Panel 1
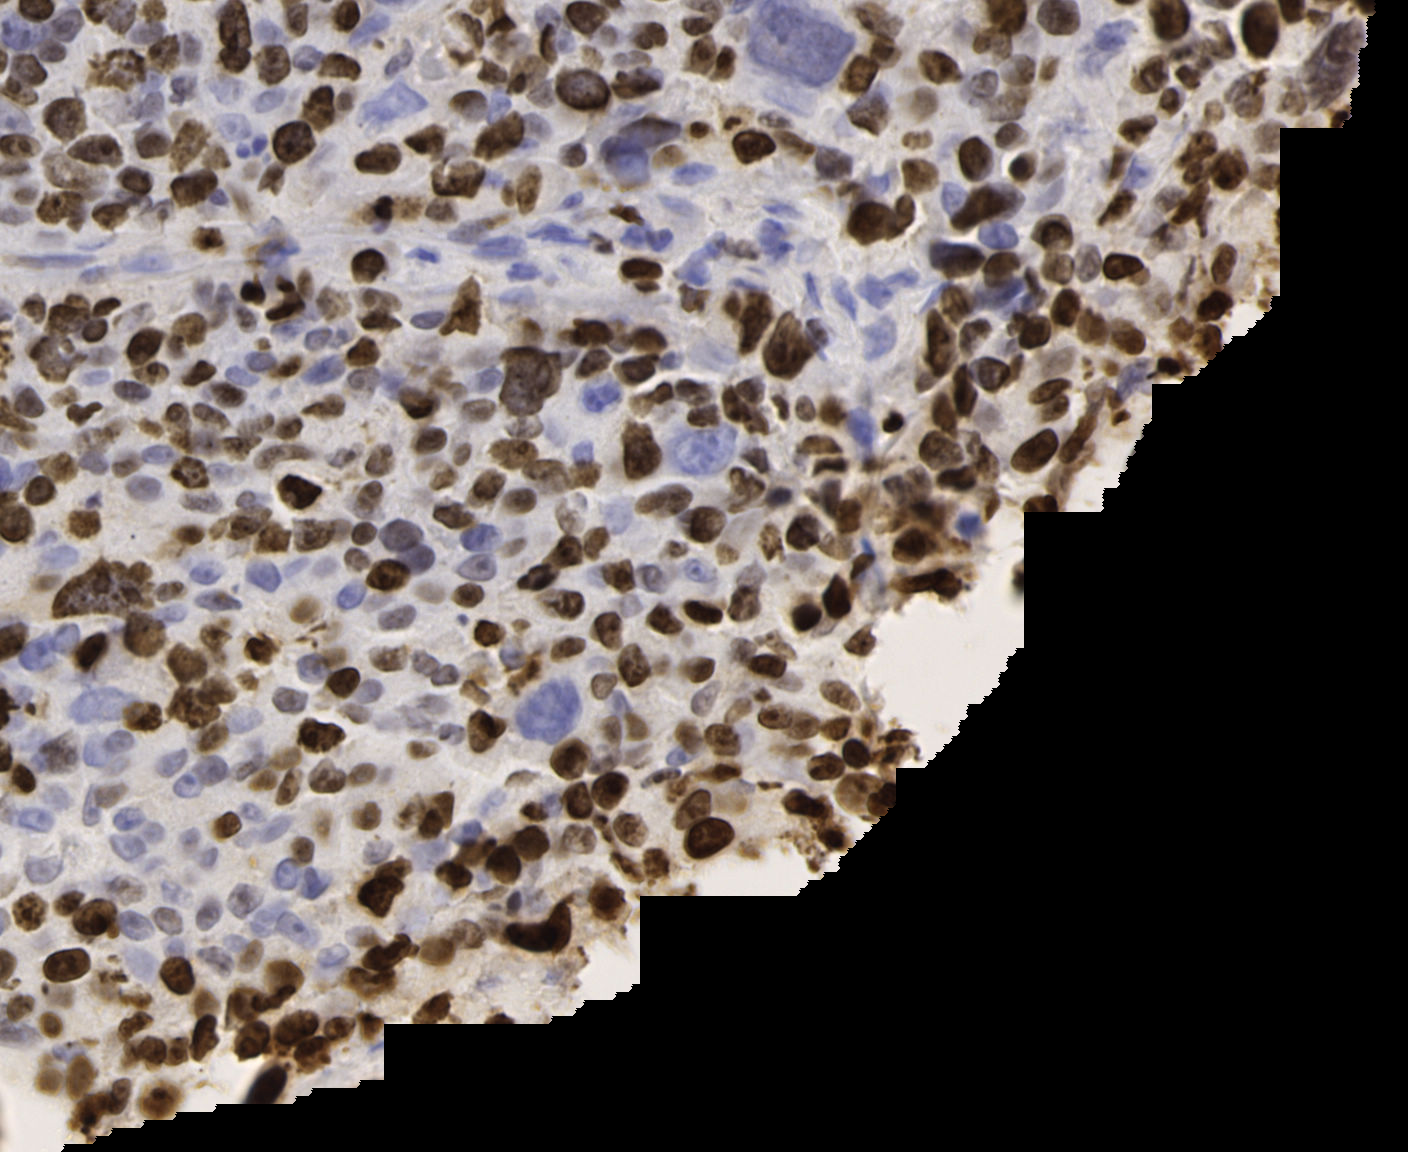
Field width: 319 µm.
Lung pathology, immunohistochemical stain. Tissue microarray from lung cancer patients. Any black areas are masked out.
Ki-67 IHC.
The field consists mainly of tumor tissue.
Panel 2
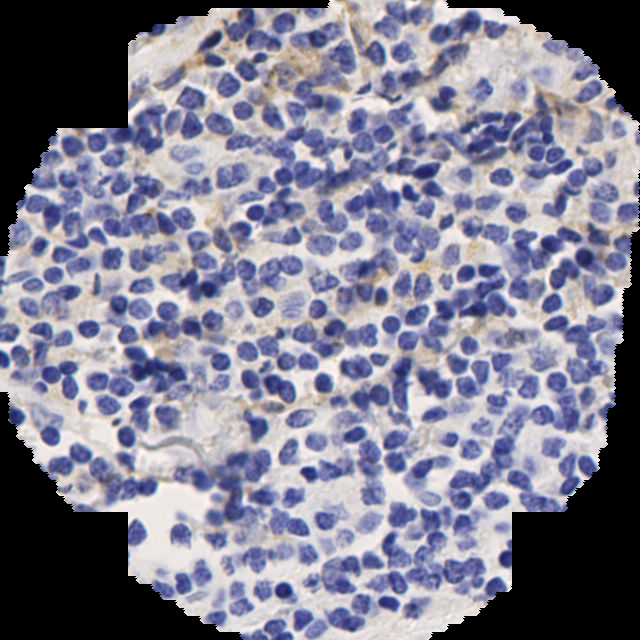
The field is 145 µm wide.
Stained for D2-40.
This field shows immune cells.
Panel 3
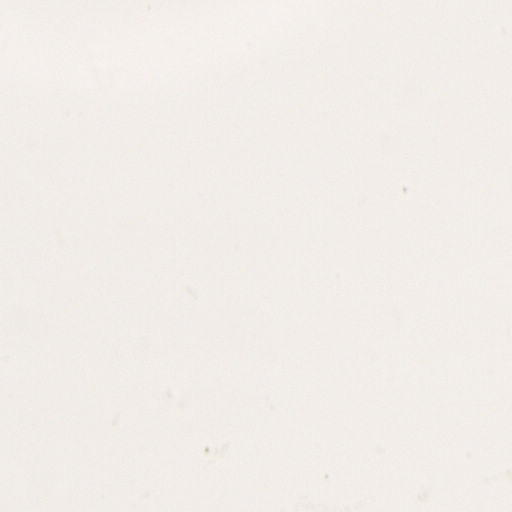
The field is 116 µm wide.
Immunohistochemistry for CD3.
Labeled "background".
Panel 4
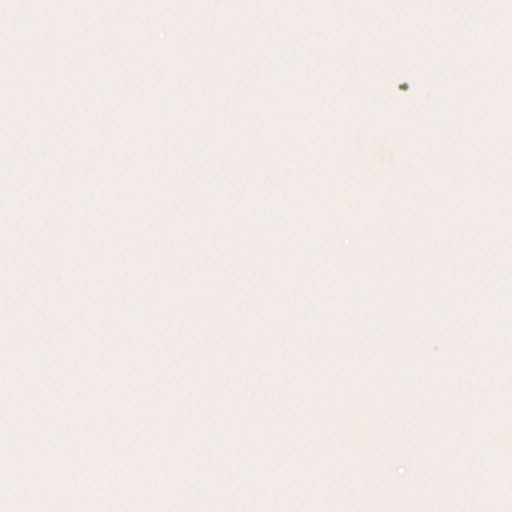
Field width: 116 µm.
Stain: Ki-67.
Tissue type: background.